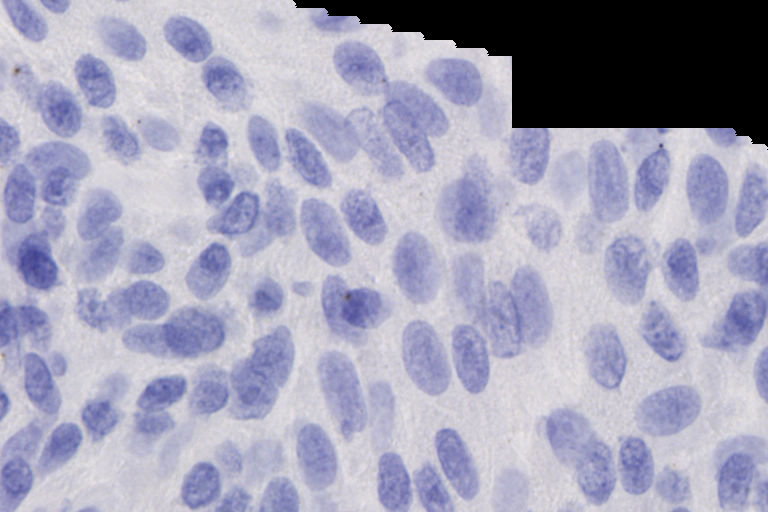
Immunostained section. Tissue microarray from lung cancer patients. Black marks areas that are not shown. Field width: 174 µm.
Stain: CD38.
This field shows tumor tissue.